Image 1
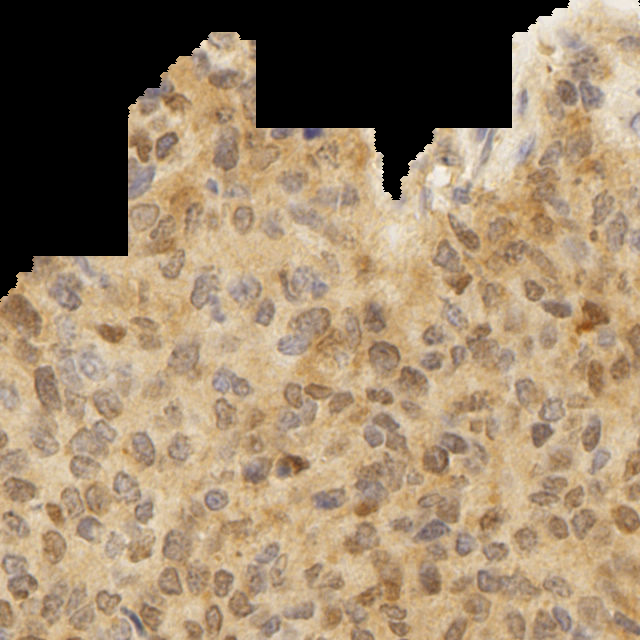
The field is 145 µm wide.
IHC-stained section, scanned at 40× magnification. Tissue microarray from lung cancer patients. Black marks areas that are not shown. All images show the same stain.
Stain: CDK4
Tissue: tumor
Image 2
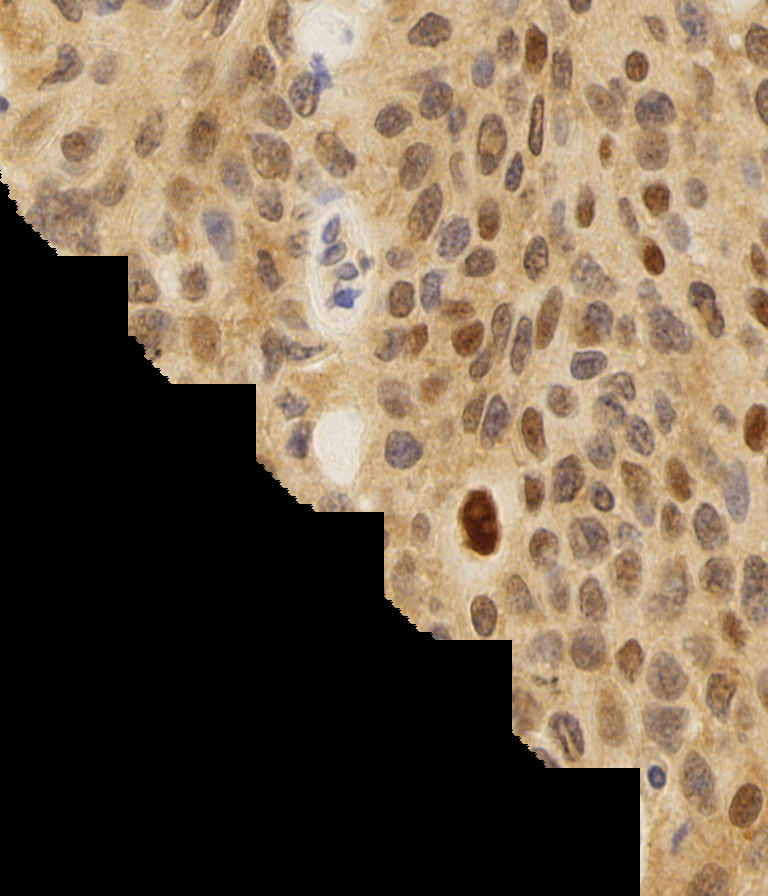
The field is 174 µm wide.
Tissue: tumor
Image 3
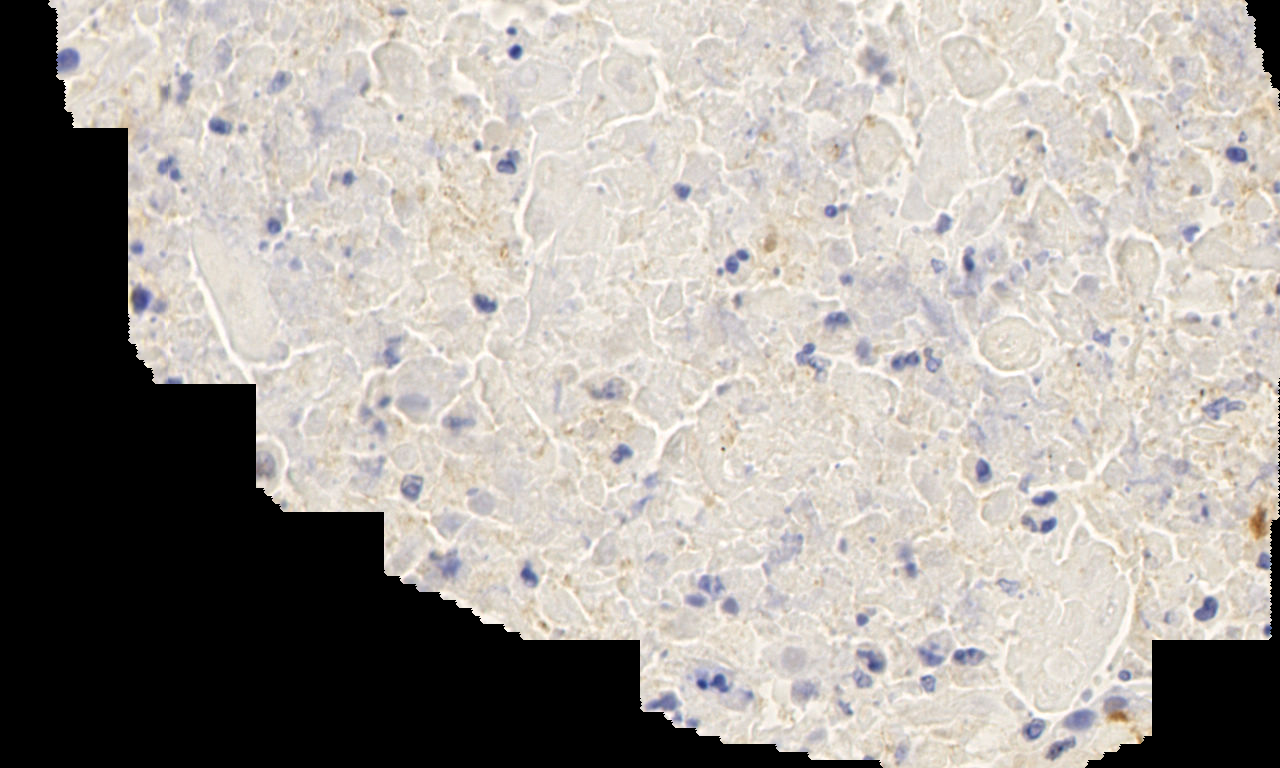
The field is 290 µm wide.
Tissue: necrosis
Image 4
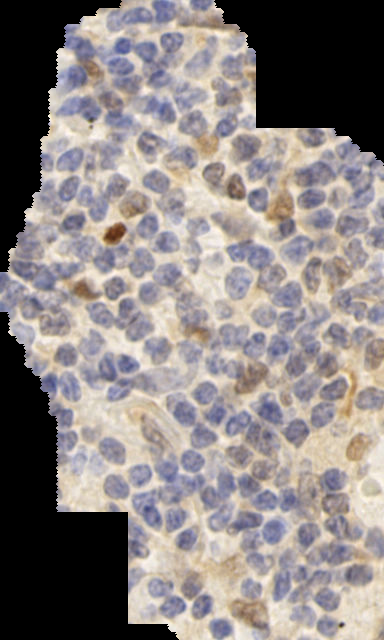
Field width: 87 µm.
Tissue: immune cells